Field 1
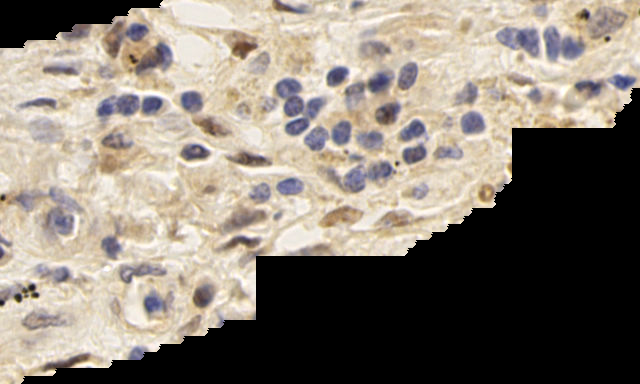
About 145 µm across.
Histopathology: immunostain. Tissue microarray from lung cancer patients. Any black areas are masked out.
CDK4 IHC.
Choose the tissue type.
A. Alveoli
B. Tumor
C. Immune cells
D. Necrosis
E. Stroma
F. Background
E. Stroma
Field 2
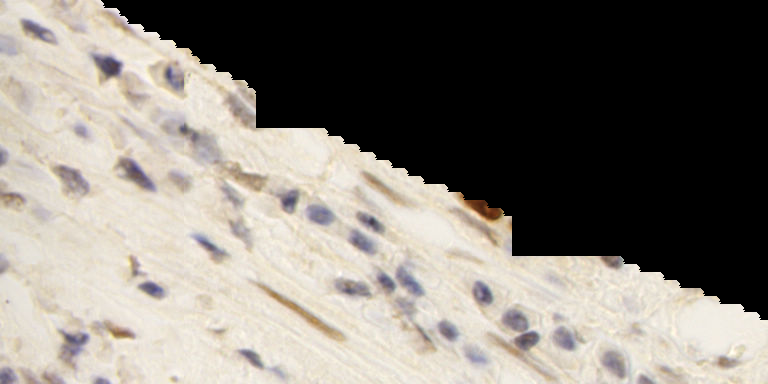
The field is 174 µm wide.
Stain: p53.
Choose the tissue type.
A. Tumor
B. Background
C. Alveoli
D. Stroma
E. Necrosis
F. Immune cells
D. Stroma